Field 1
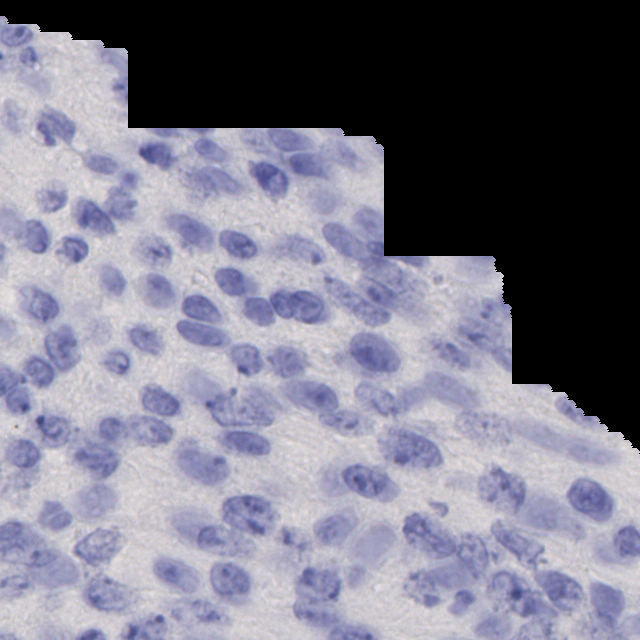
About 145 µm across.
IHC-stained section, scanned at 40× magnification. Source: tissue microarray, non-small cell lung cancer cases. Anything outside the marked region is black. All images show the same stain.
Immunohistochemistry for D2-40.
This field shows tumor tissue.
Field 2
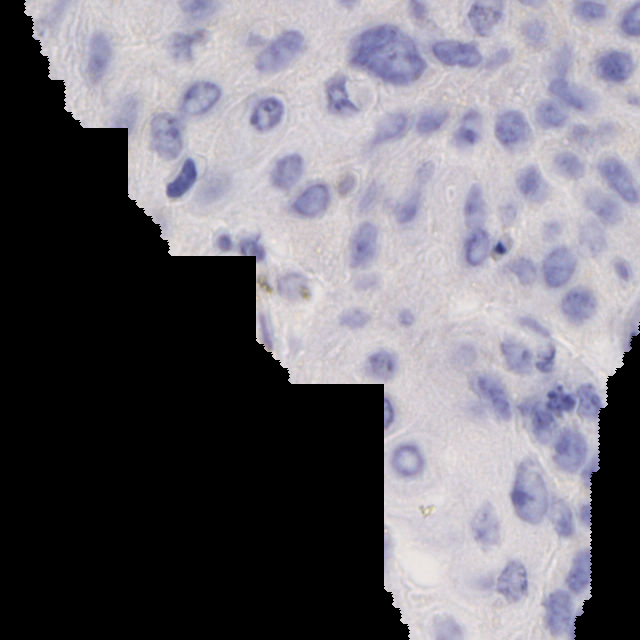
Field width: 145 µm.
Tissue type: tumor tissue.